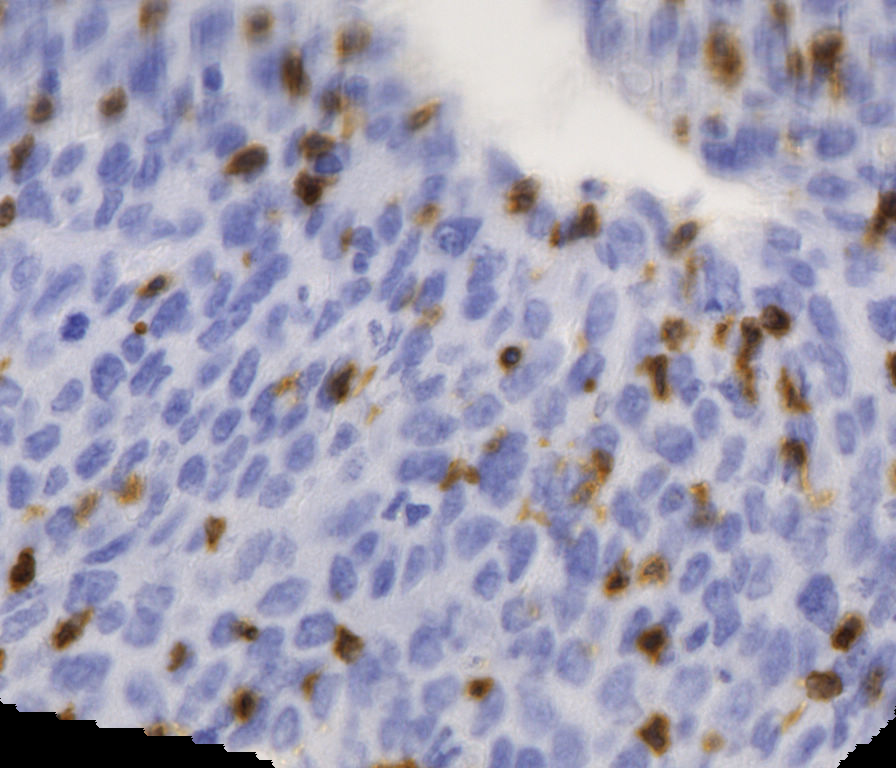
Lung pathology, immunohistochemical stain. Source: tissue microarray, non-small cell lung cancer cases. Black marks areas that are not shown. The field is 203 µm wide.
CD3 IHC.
The field consists mainly of tumor.